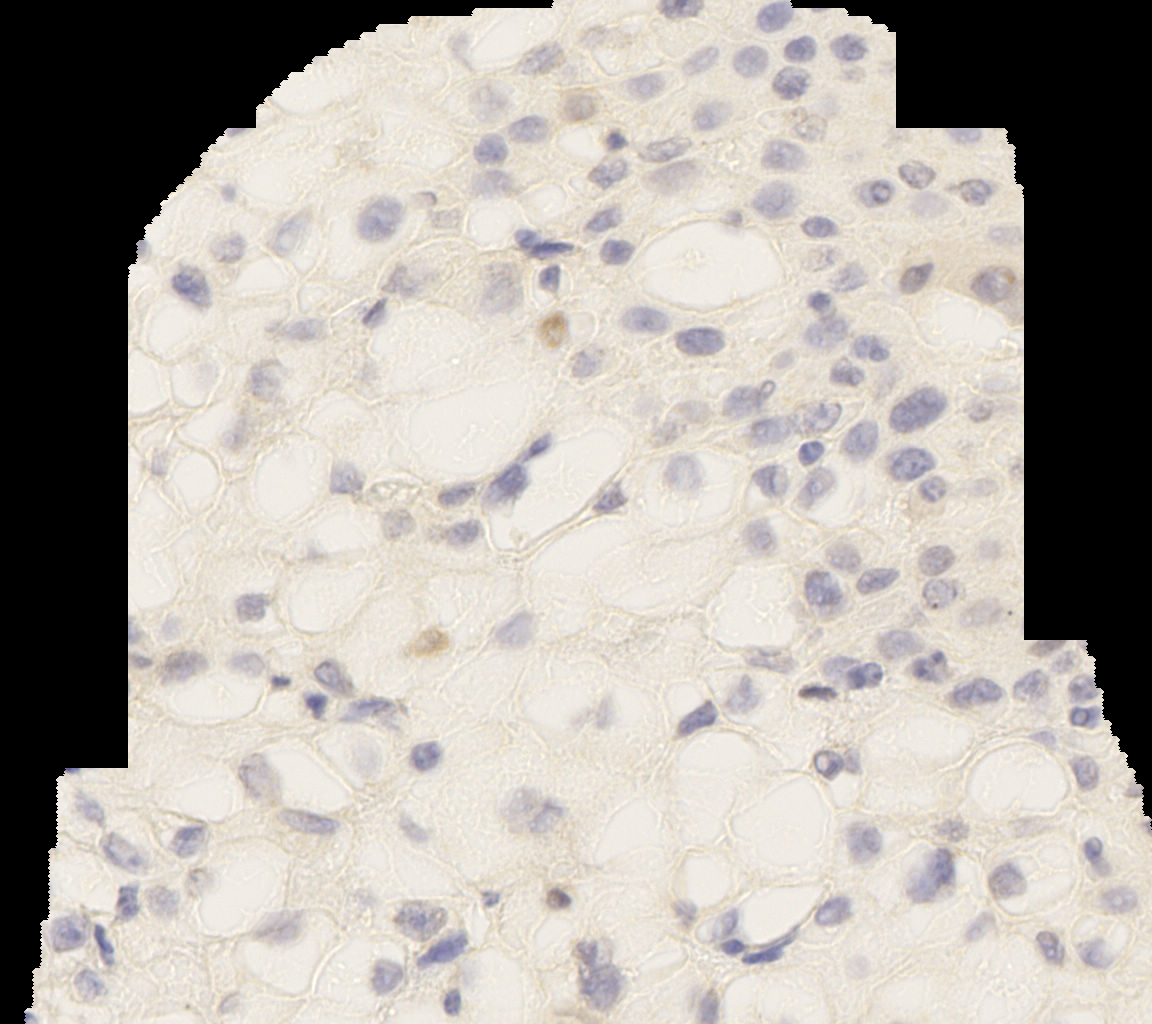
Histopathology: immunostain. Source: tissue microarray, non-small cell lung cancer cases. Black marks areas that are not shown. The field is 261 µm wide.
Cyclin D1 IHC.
Tissue type: tumor tissue.